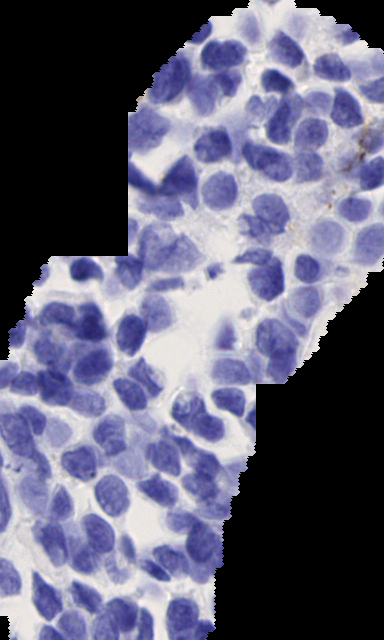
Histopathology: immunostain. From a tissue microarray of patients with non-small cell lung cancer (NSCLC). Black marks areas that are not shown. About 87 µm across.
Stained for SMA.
This field shows tumor.